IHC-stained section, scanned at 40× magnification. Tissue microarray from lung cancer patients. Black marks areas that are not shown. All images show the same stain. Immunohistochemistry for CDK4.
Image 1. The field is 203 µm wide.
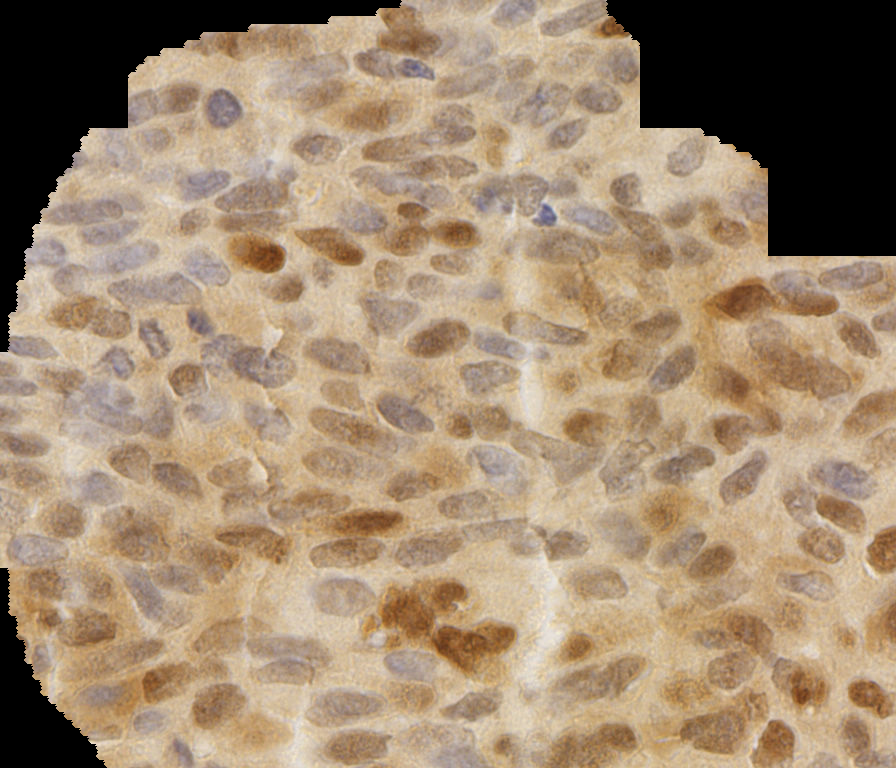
Tissue: tumor
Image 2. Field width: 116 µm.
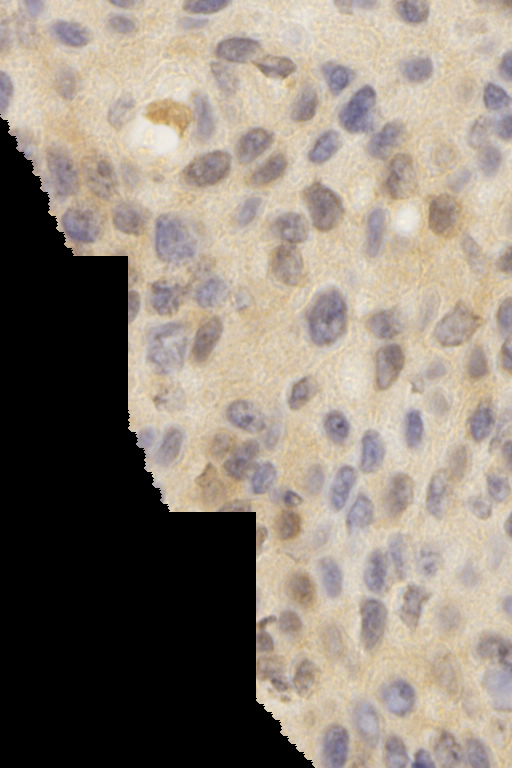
Tissue: tumor
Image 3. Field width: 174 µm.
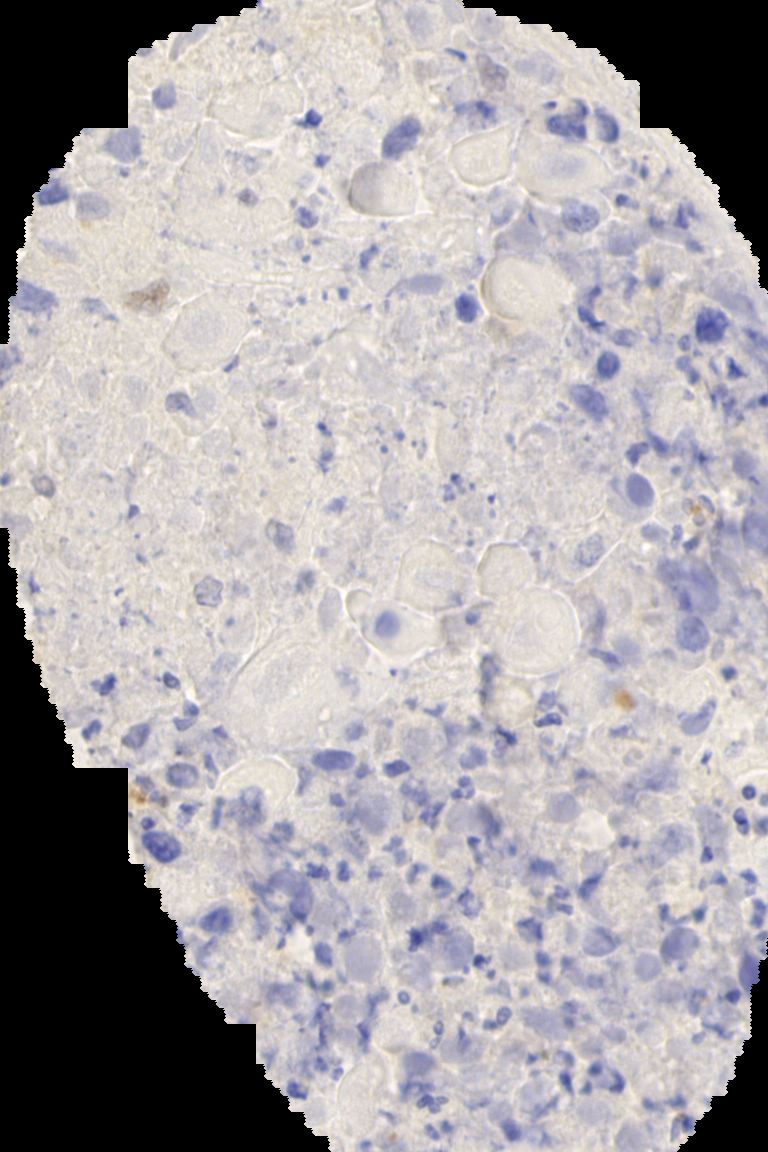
Tissue: necrosis